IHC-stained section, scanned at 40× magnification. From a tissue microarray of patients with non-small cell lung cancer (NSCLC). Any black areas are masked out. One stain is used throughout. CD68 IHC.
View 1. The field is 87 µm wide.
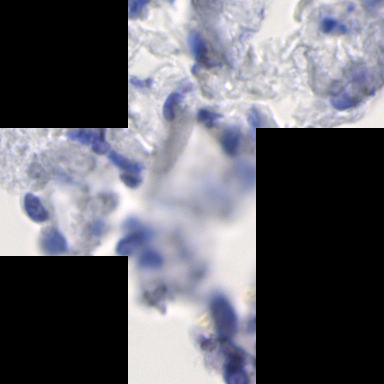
This field shows alveolar tissue.
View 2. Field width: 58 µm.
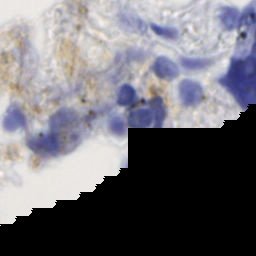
Tissue type: alveolar tissue.